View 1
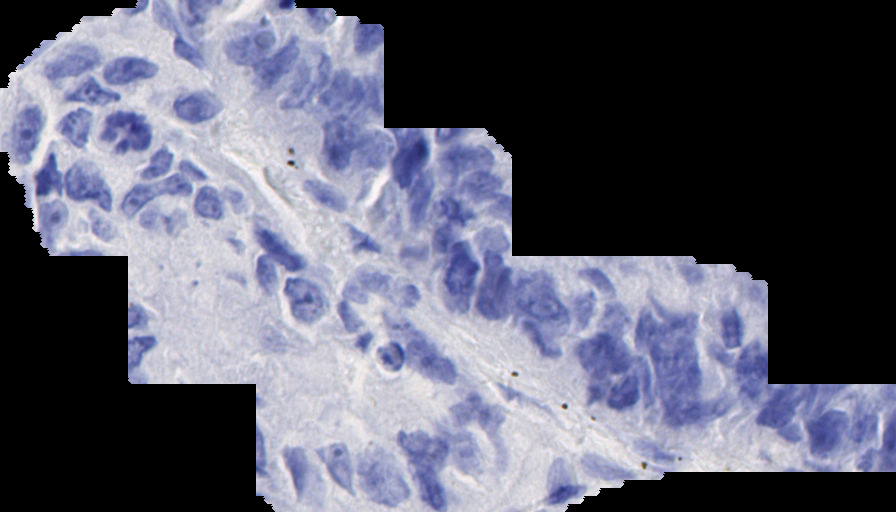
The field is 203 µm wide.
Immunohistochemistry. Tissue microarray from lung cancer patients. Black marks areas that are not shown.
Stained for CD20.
Predominantly tumor.
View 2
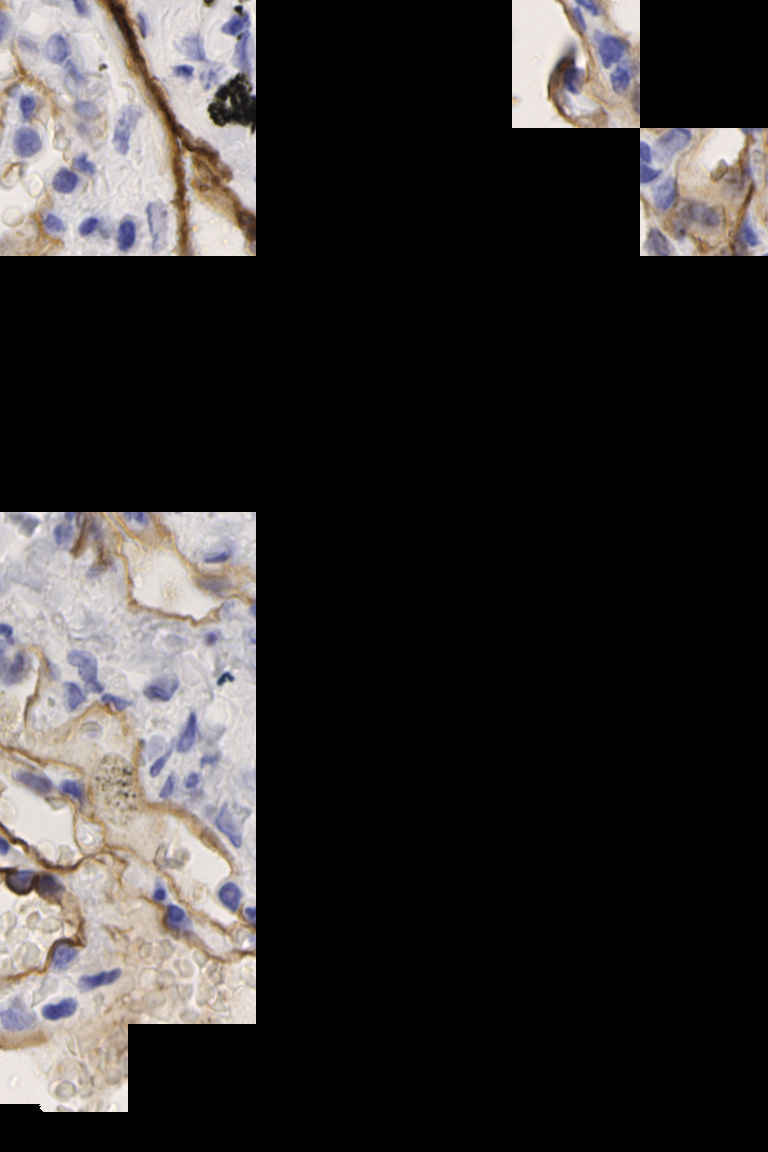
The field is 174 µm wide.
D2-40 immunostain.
The field consists mainly of alveoli.